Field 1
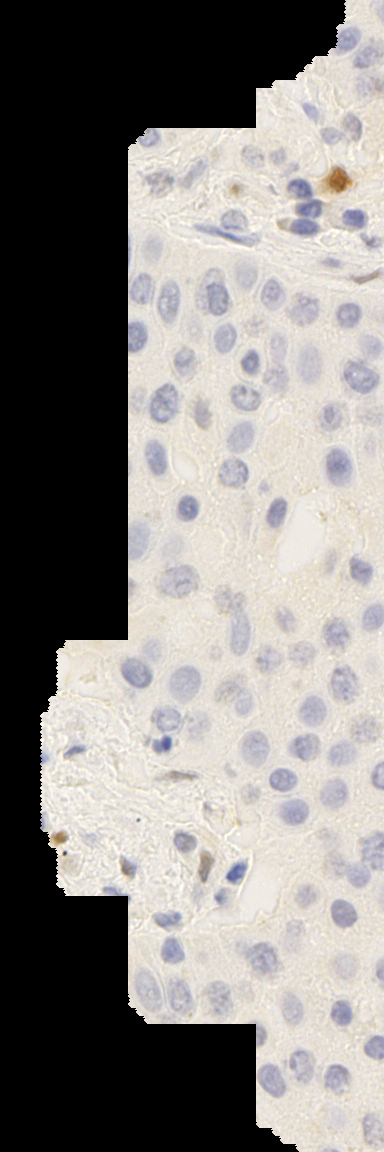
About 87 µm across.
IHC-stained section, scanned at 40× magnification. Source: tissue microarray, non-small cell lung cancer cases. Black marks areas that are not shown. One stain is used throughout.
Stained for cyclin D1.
This field shows tumor tissue.
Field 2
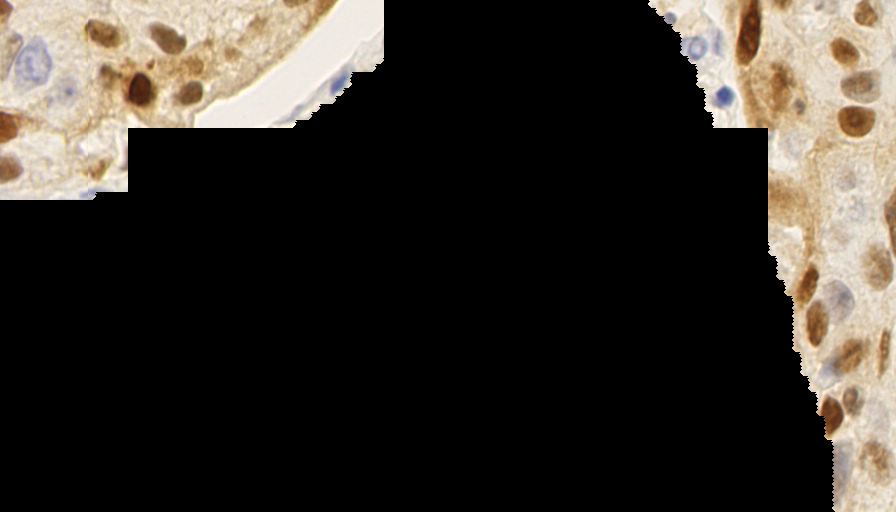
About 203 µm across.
Tissue type: tumor tissue.
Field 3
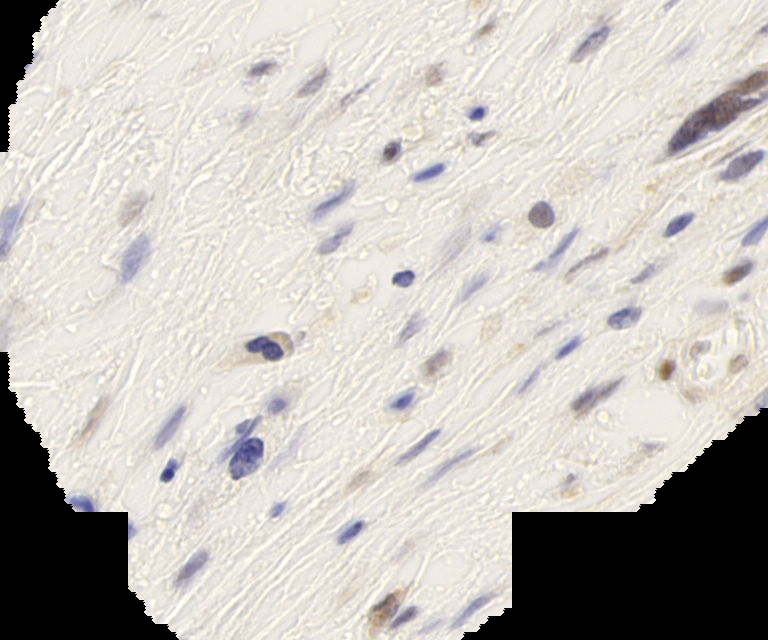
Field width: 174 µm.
Tissue type: stromal tissue.
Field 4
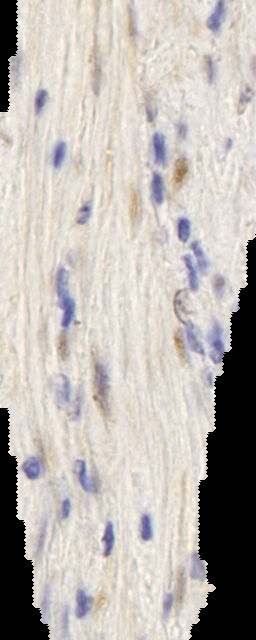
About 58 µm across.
This field shows stromal tissue.